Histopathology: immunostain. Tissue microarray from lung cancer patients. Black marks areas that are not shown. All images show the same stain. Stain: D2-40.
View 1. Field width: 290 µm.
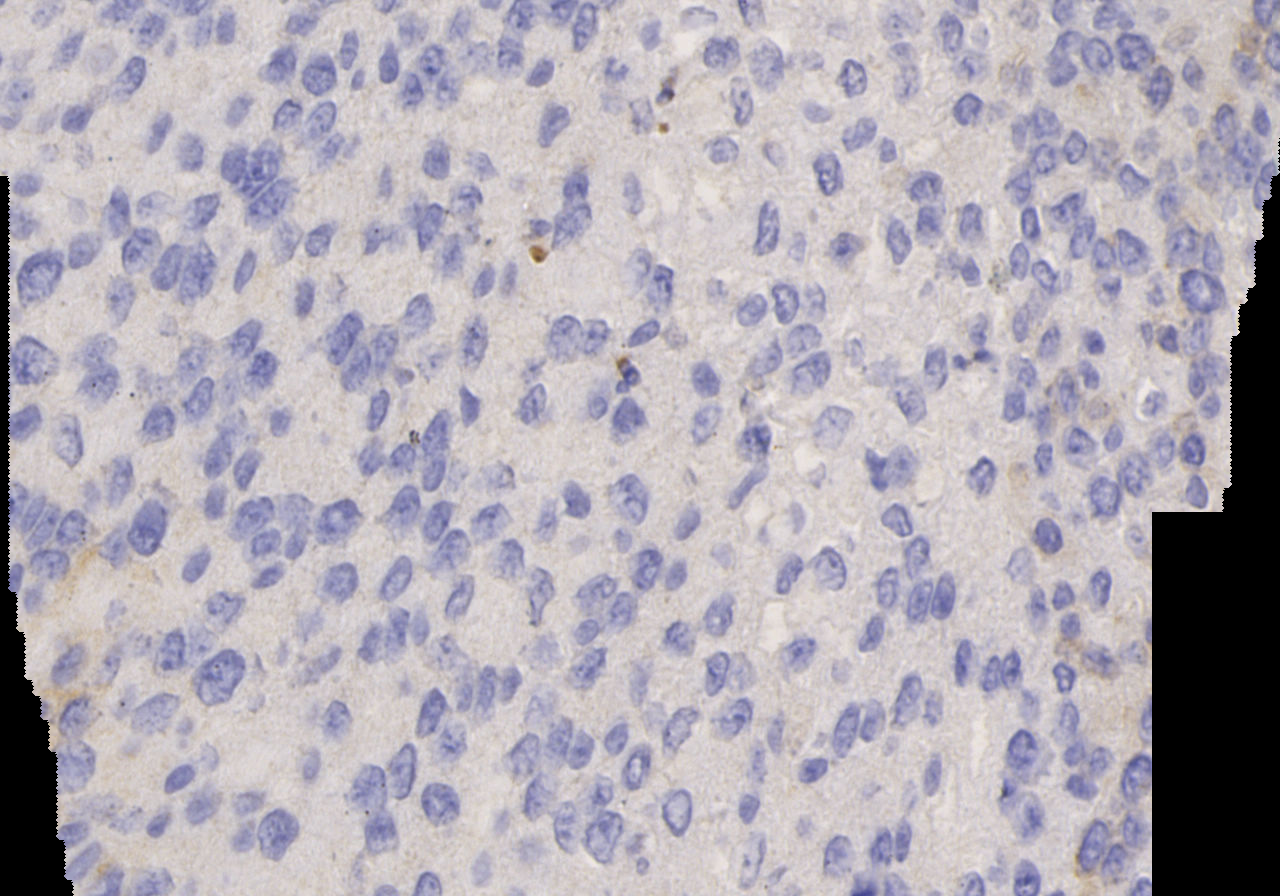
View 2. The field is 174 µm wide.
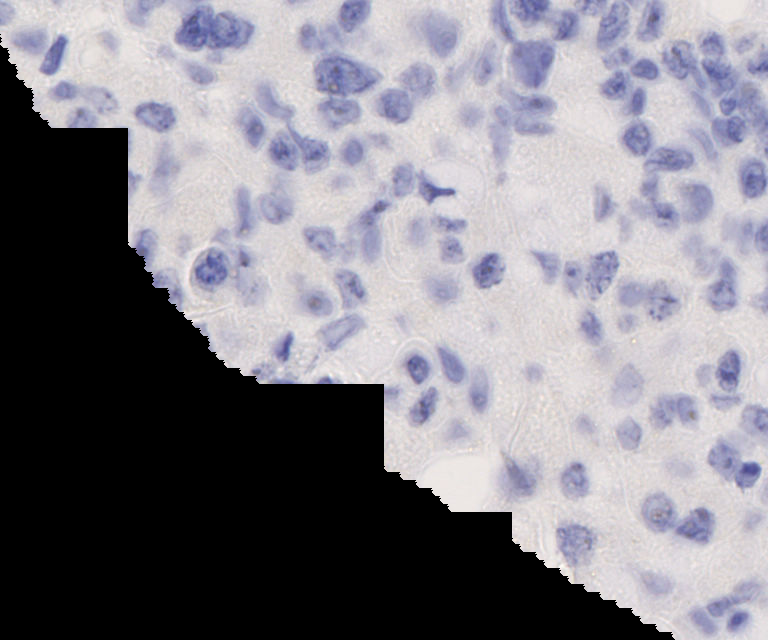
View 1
The region was marked as tumor tissue.
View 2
The region was marked as tumor tissue.